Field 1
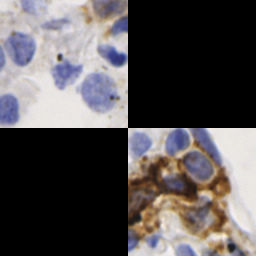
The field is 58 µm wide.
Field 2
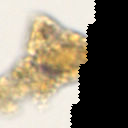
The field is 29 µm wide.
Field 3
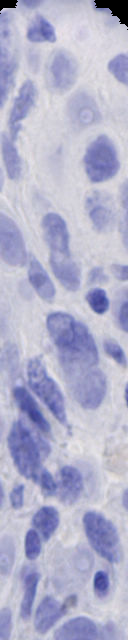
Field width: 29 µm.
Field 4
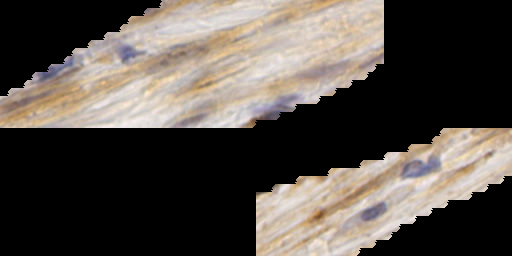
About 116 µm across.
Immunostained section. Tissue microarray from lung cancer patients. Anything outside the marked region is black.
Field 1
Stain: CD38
Tissue: alveoli
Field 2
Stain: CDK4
Tissue: alveoli
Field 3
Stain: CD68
Tissue: tumor
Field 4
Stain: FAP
Tissue: stroma